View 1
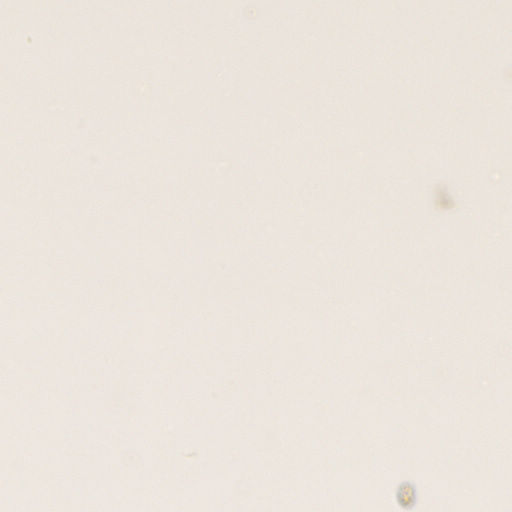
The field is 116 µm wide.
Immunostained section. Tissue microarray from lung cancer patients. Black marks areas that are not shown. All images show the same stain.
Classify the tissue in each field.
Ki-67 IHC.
Background.
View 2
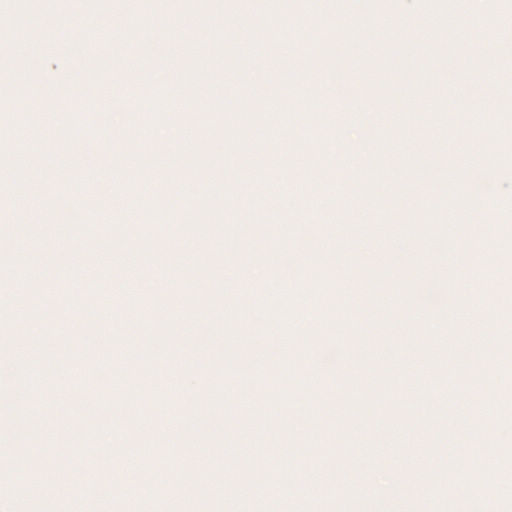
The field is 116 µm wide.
Background.
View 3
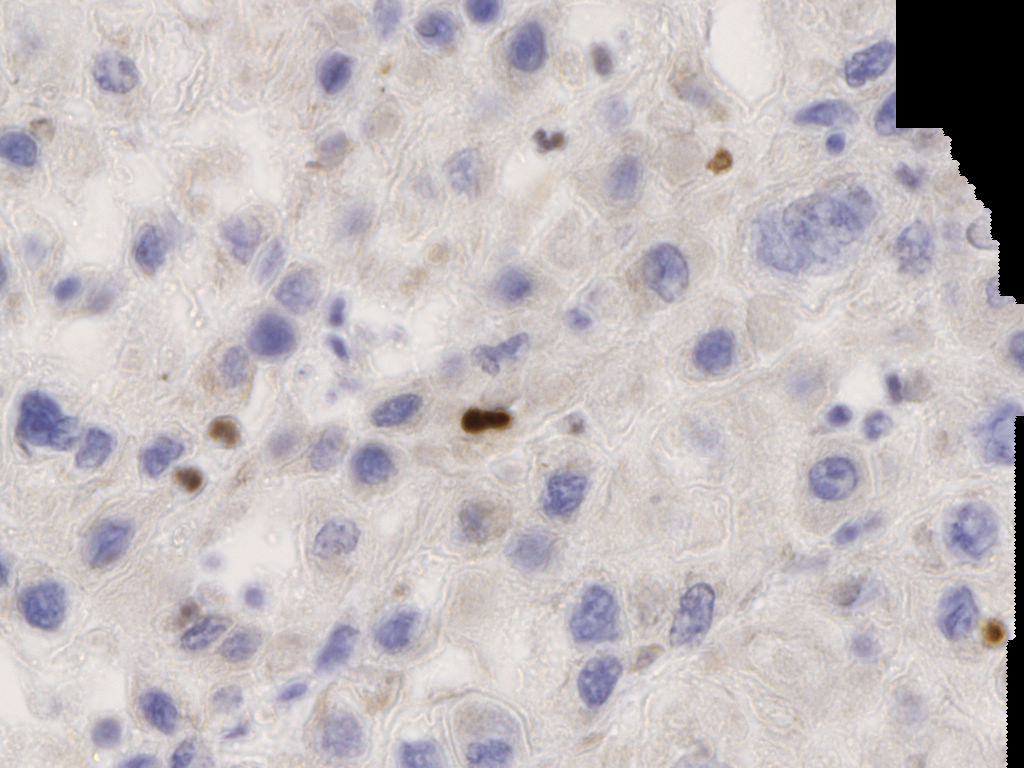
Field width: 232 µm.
Tumor.